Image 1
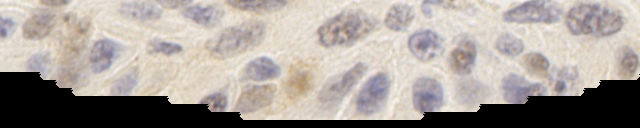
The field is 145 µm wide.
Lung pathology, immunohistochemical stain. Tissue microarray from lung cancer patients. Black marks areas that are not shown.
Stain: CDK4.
Predominantly tumor cells.
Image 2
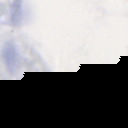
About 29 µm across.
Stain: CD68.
This field shows alveolar tissue.
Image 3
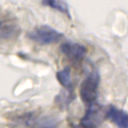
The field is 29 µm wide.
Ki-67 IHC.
Alveolar tissue.
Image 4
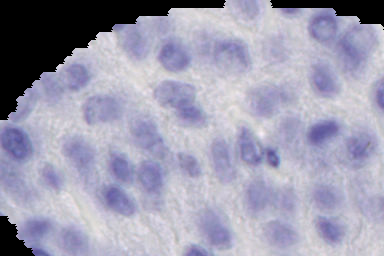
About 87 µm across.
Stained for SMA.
This field shows tumor cells.